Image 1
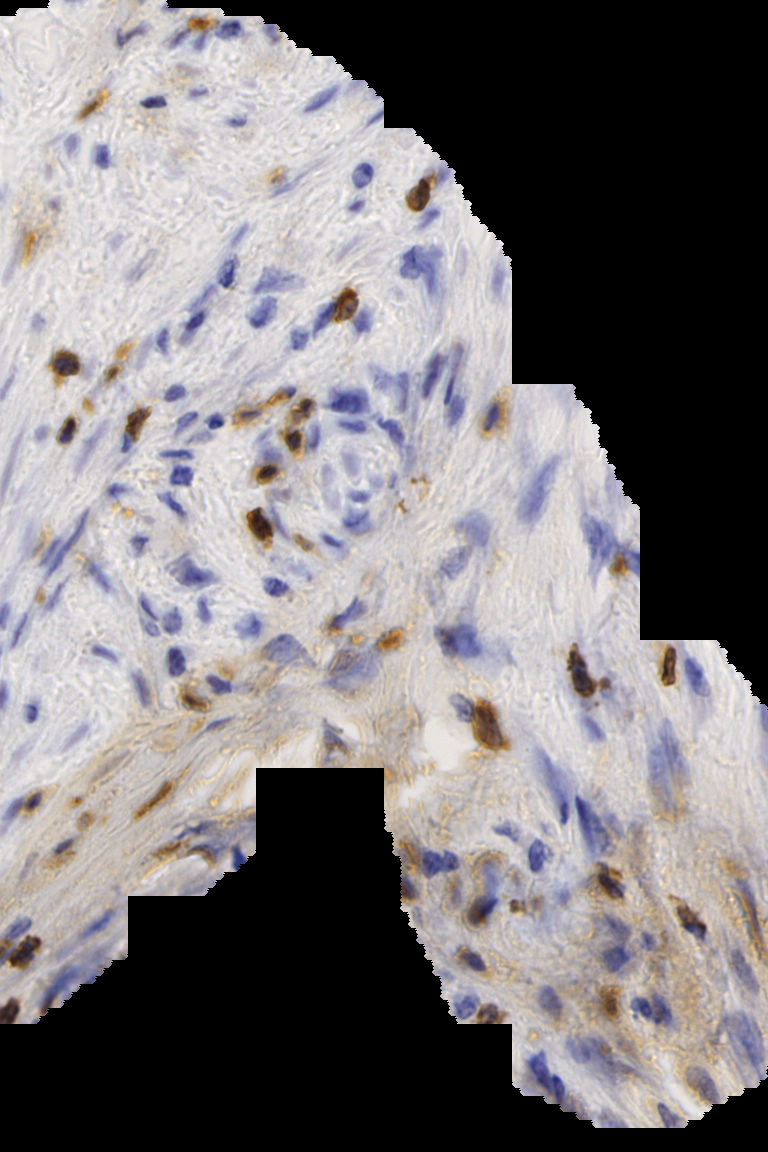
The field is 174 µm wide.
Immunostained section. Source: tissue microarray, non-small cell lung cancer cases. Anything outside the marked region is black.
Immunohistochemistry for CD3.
Stromal tissue.
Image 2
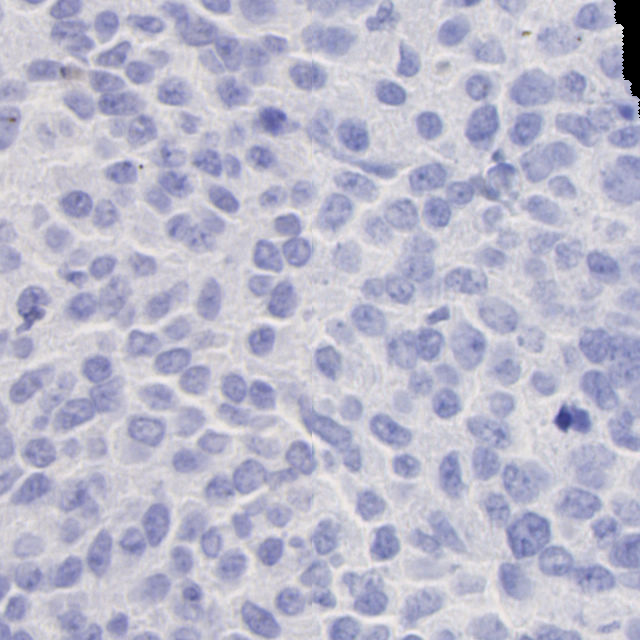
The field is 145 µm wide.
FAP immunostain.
The region was marked as tumor cells.
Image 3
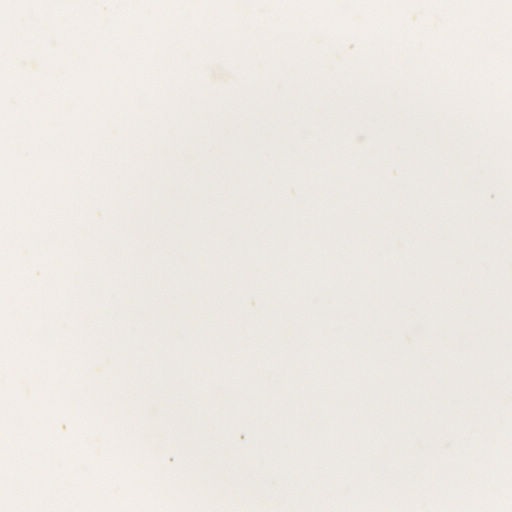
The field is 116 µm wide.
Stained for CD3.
Background.
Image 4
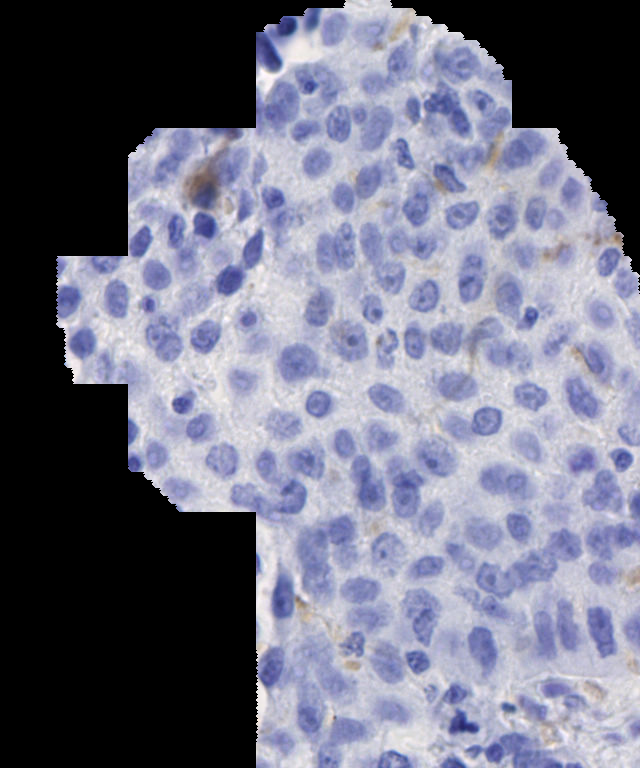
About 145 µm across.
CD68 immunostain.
Predominantly tumor cells.